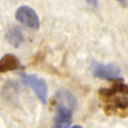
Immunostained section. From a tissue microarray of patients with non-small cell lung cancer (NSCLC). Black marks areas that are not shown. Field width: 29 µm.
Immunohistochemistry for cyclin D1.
Alveoli.